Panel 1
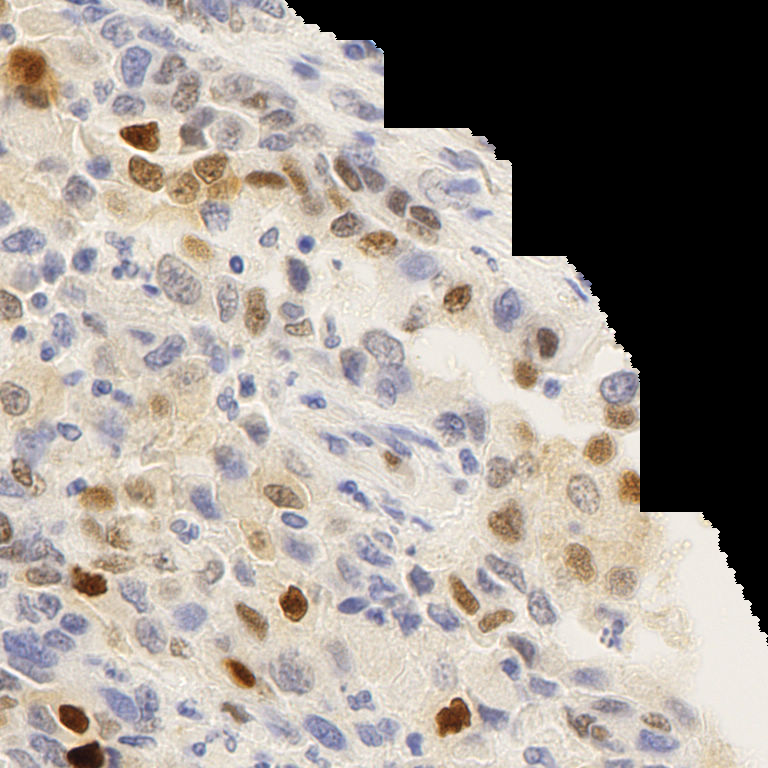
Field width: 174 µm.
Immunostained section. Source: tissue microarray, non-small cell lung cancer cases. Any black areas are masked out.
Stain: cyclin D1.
{"tissue": "tumor"}
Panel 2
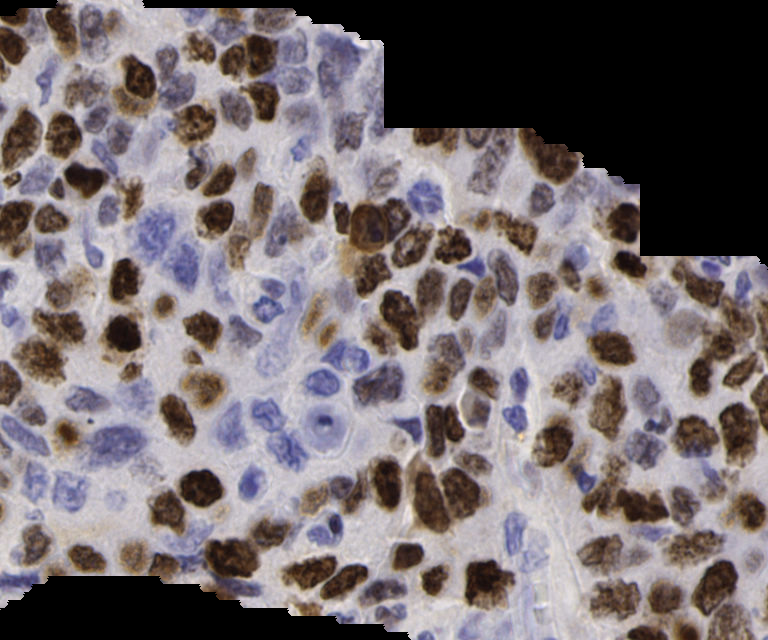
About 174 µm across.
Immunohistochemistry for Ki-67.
{"tissue": "tumor"}
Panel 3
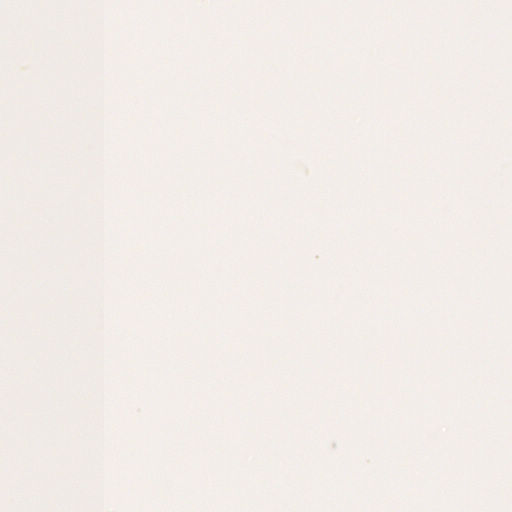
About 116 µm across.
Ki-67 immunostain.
{"tissue": "background"}
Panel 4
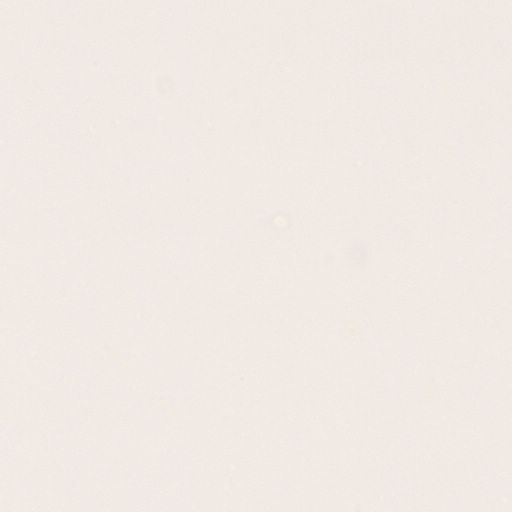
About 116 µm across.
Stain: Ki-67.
{"tissue": "background"}